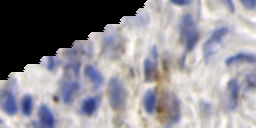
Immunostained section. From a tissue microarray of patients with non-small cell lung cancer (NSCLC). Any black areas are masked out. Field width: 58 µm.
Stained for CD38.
Predominantly alveolar tissue.